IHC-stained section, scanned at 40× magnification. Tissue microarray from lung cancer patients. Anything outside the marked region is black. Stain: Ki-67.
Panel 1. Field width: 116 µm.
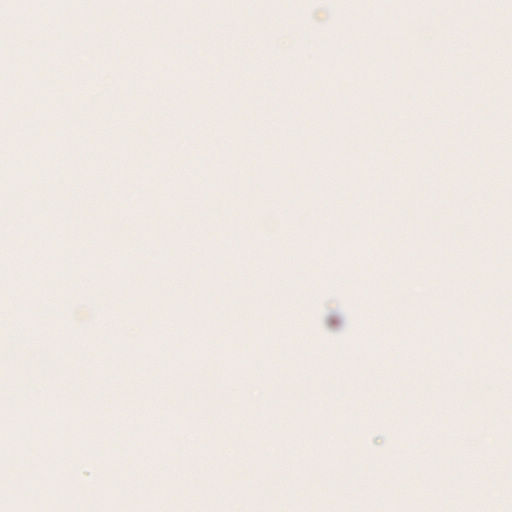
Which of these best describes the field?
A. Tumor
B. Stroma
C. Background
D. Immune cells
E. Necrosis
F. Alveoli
C. Background
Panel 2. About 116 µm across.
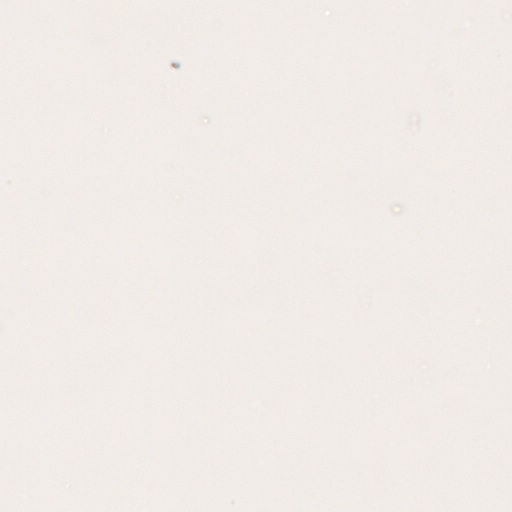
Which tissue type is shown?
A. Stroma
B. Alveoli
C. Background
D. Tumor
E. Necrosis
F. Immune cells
C. Background